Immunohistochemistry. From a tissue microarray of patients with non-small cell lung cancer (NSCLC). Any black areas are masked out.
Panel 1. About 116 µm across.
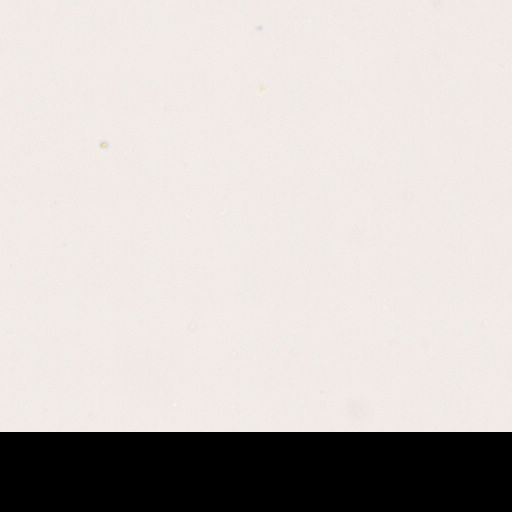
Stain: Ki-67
Tissue: background
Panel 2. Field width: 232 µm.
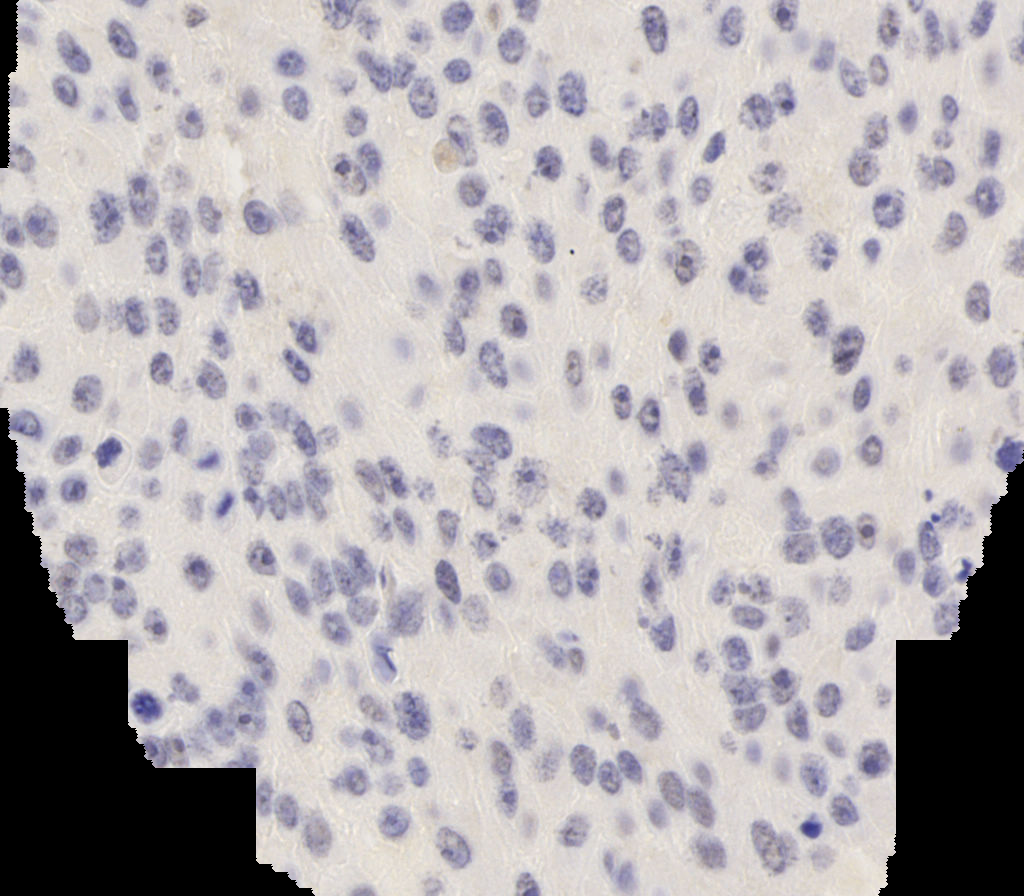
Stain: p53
Tissue: tumor
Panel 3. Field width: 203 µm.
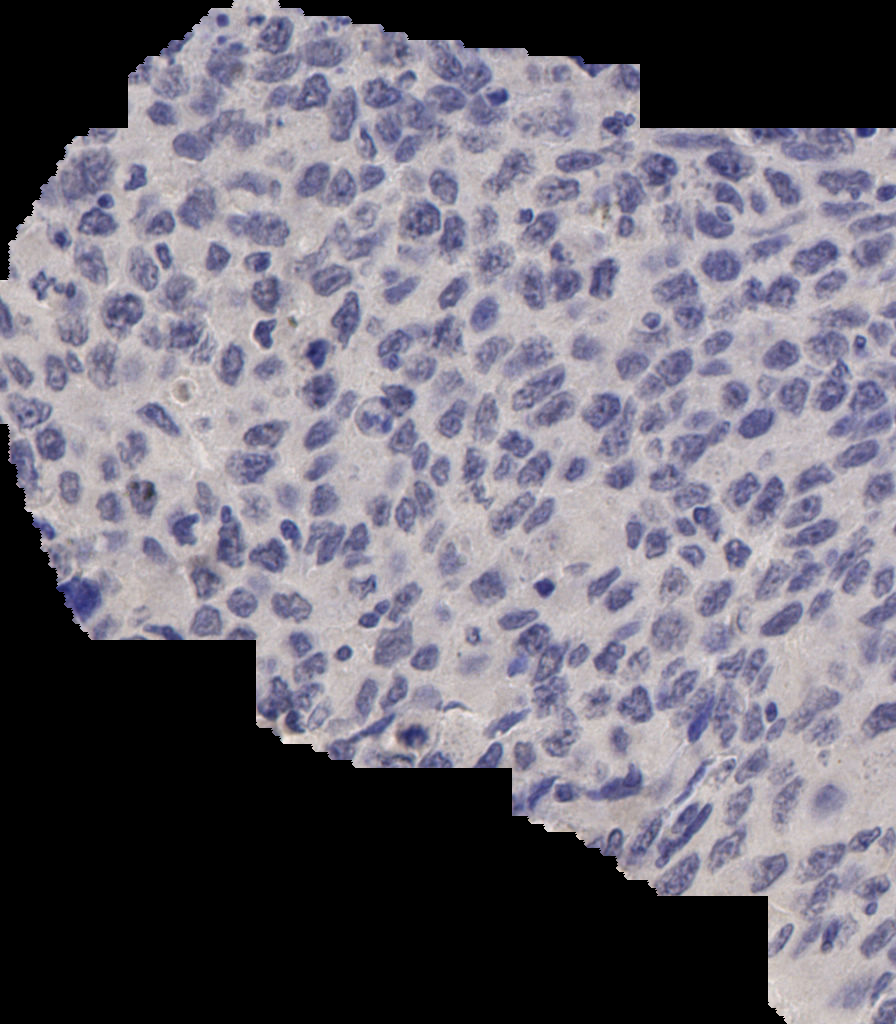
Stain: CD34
Tissue: tumor